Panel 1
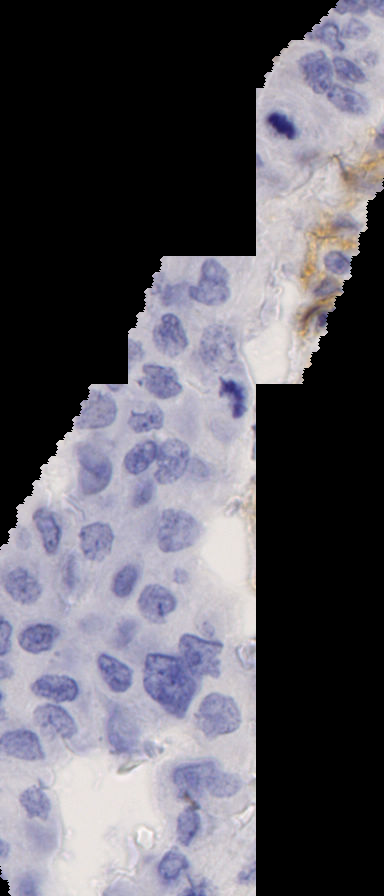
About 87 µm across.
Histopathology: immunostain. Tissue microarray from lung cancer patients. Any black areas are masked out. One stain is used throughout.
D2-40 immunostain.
{"tissue": "tumor"}
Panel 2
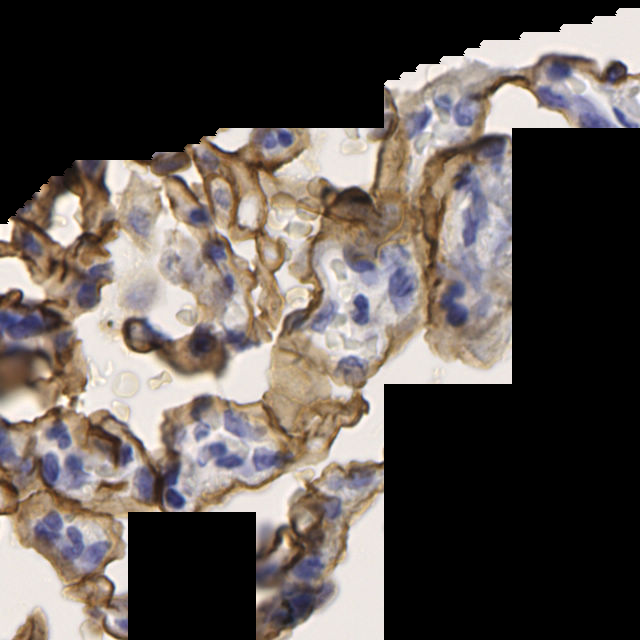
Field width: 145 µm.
{"tissue": "alveoli"}
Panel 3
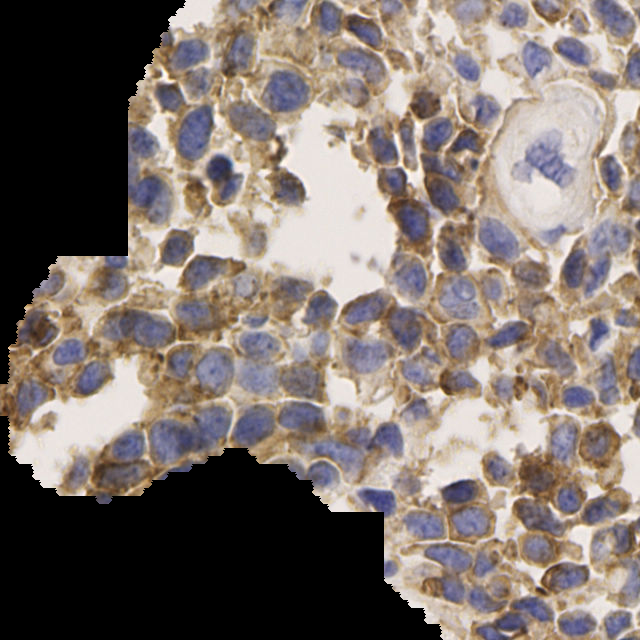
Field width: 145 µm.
{"tissue": "tumor"}